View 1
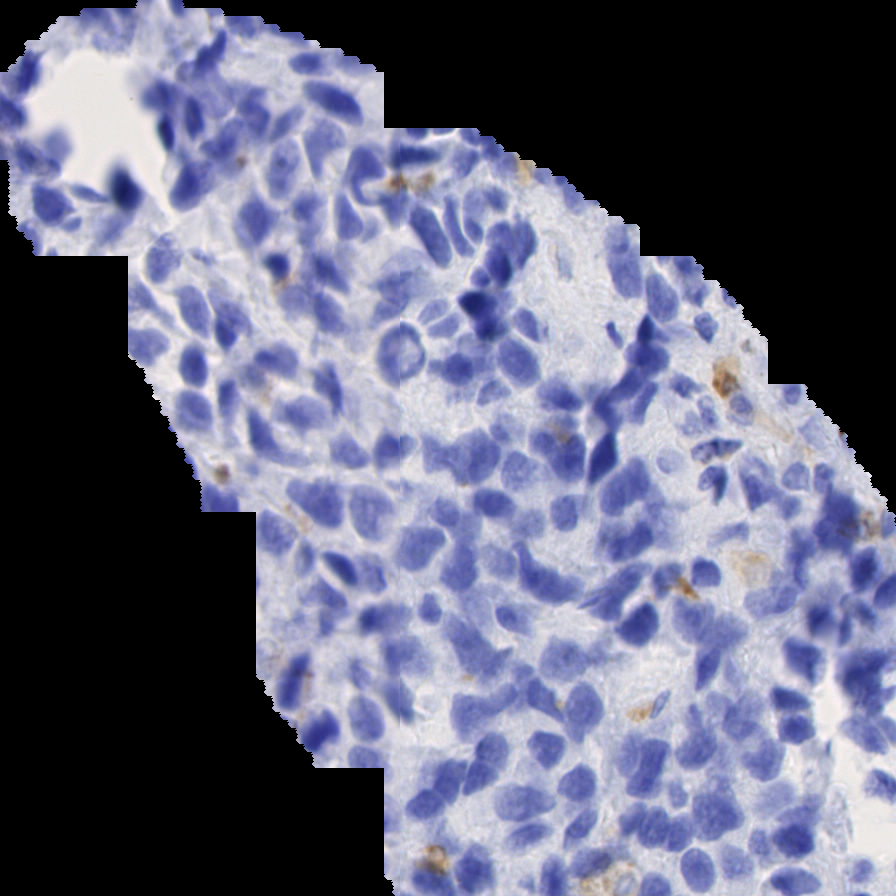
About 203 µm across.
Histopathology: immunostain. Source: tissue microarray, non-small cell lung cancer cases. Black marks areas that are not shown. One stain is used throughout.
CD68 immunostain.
This field shows tumor.
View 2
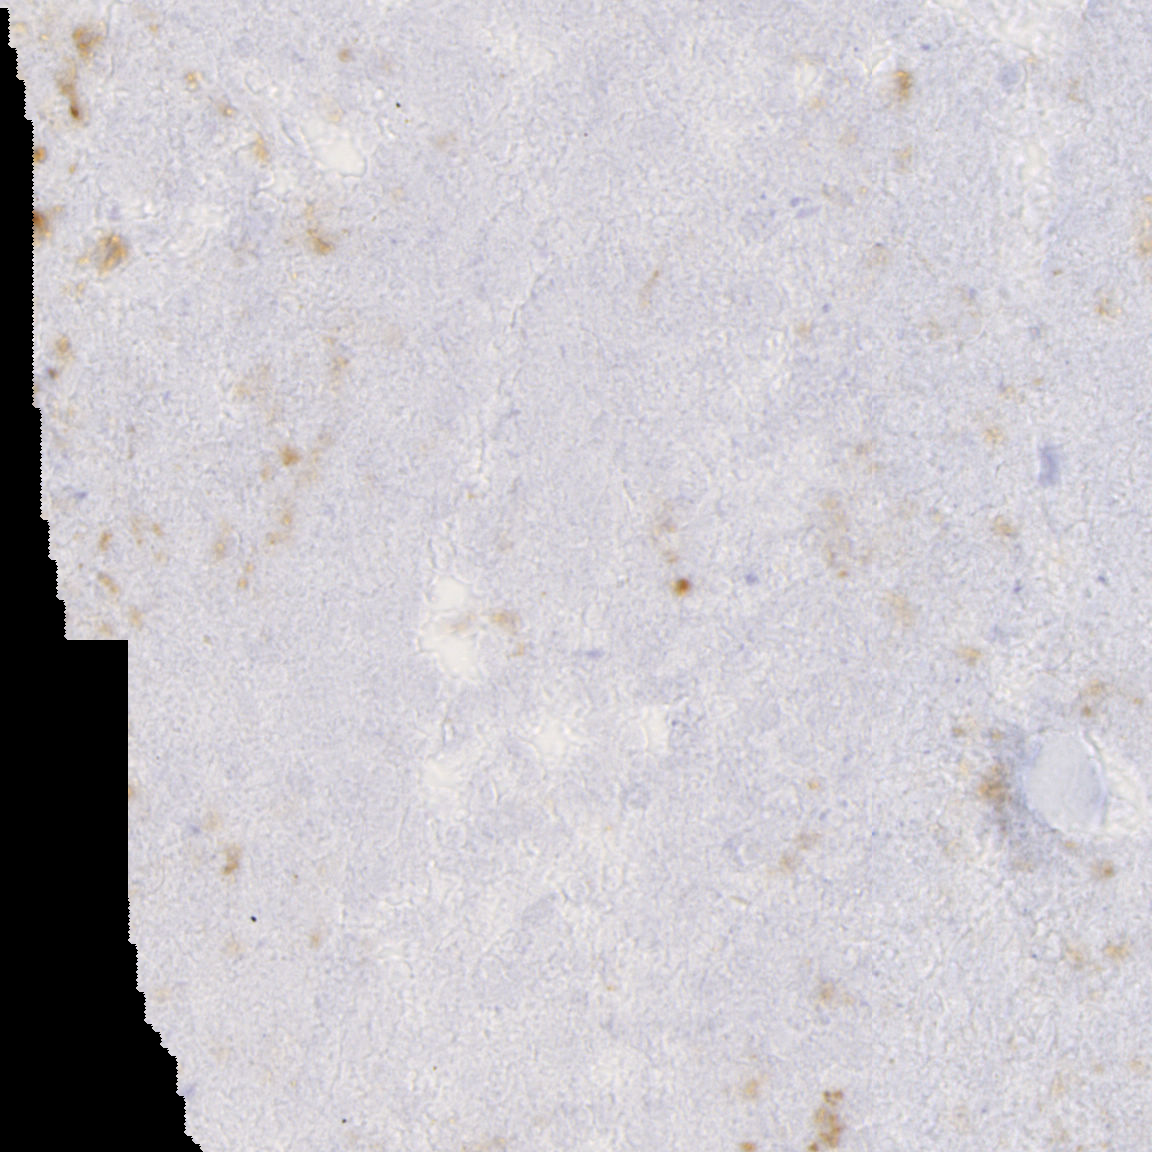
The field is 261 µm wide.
Tissue type: necrotic tissue.
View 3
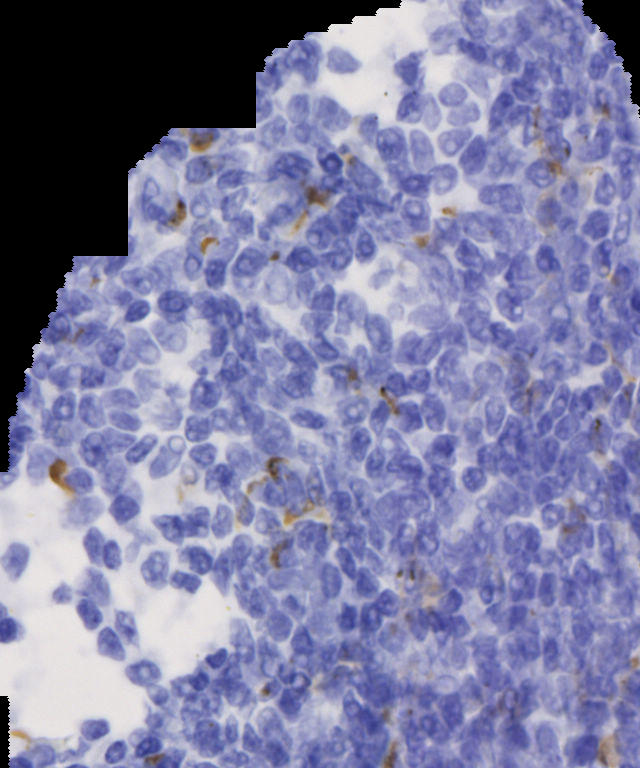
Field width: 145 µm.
Immune cells.